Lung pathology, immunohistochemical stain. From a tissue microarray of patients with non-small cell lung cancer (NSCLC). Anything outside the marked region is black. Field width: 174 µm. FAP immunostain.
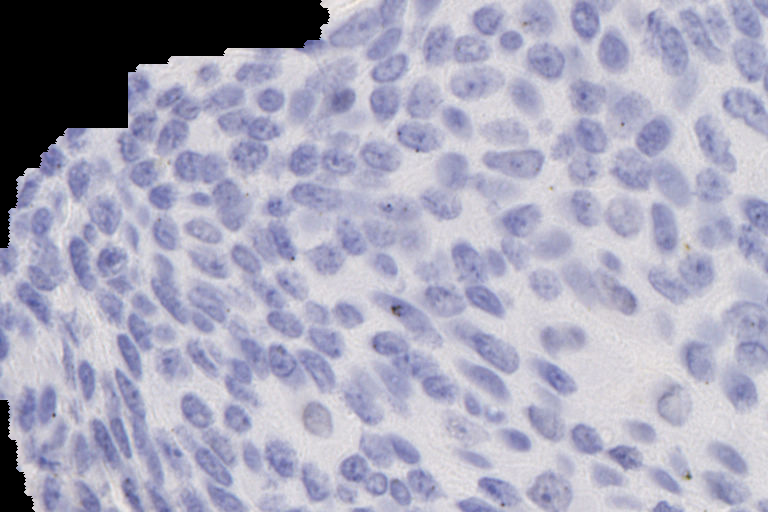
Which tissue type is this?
Tumor cells.